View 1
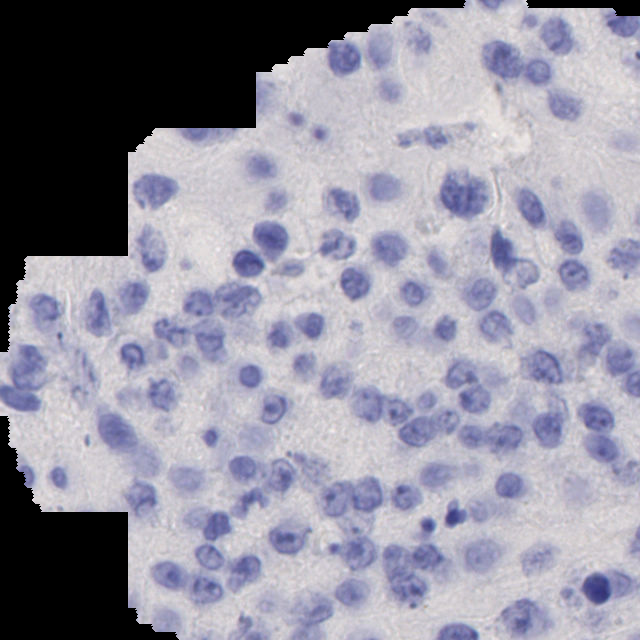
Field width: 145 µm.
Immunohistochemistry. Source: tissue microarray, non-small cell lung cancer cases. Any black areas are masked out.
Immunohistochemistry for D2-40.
The field consists mainly of tumor.
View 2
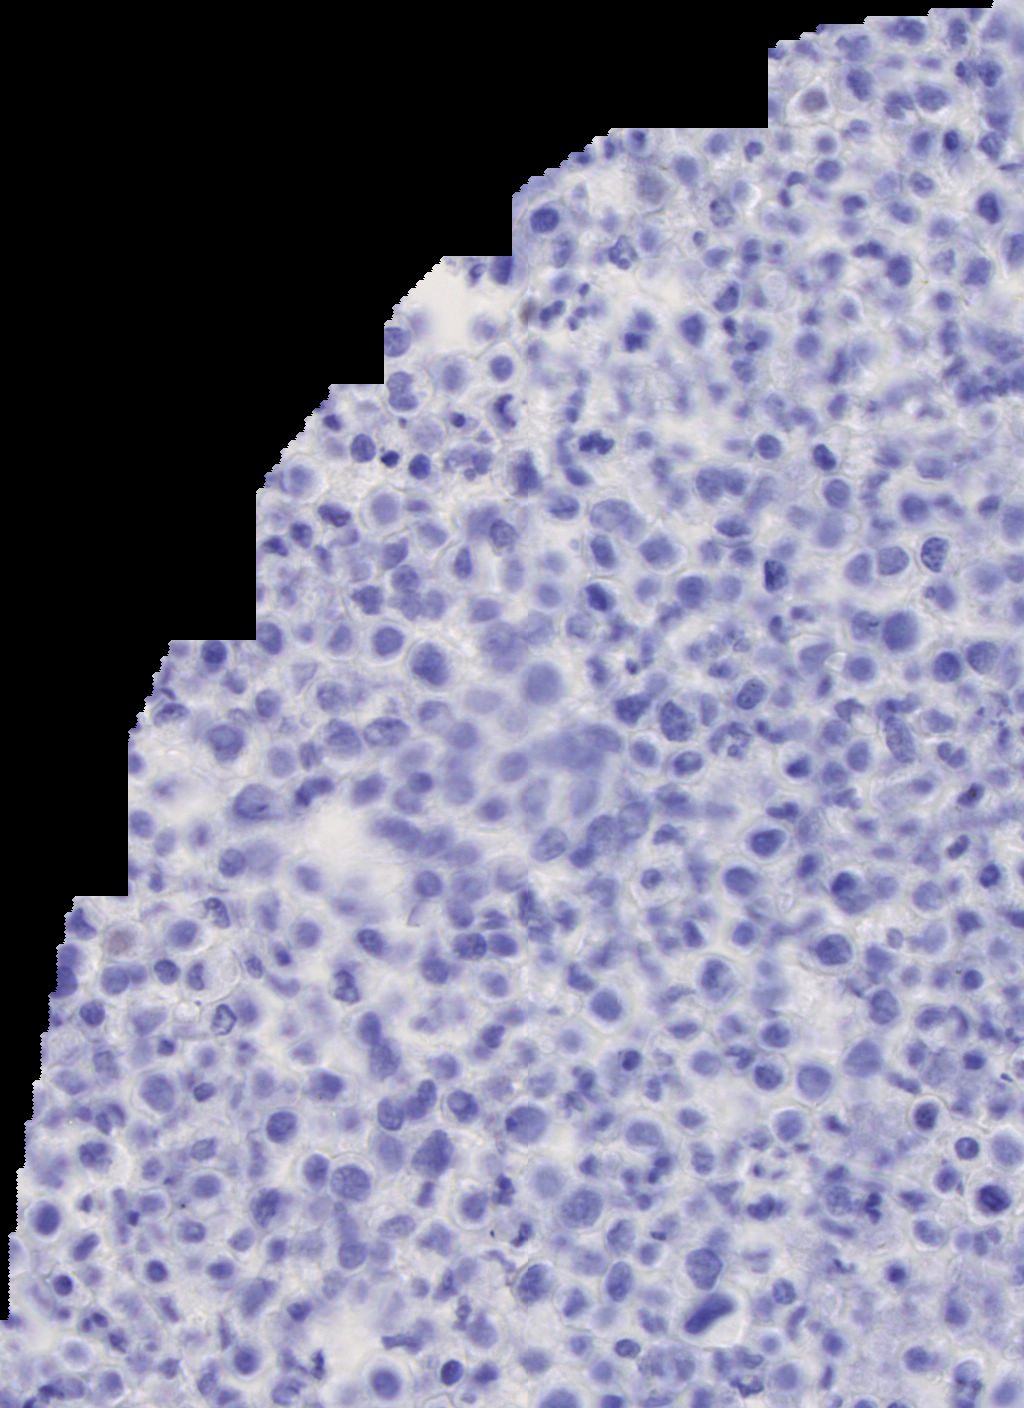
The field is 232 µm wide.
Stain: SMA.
The field consists mainly of tumor.